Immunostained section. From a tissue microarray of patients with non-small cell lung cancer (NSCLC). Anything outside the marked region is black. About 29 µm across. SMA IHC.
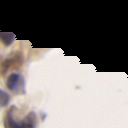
Tissue: alveoli